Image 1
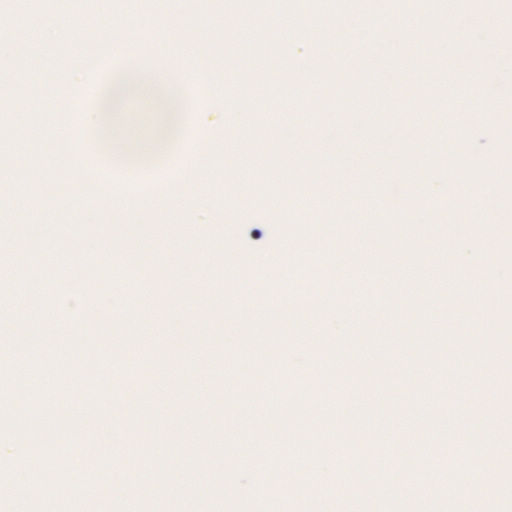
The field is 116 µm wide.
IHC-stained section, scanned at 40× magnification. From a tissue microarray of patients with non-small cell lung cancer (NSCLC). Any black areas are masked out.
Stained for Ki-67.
Tissue type: background.
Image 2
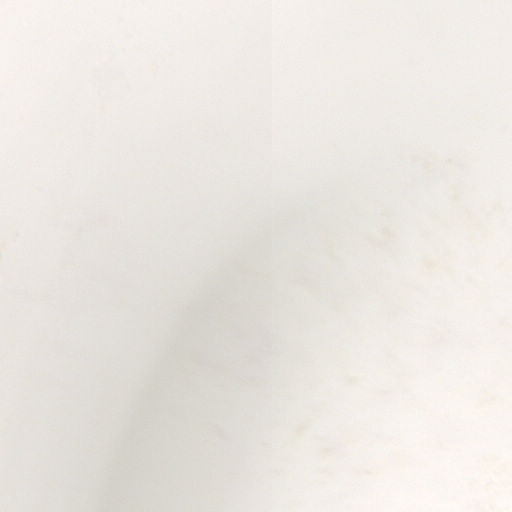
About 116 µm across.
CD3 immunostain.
Tissue type: background.